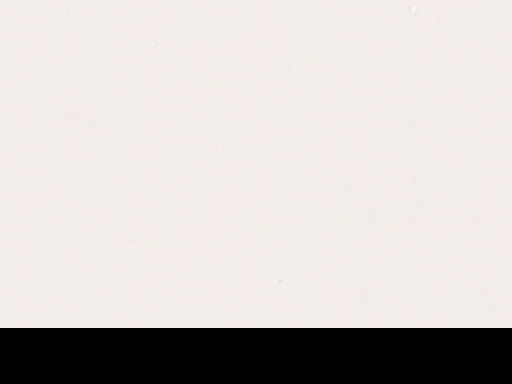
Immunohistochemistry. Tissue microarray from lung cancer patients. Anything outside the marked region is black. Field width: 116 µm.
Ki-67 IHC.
Tissue type: background.